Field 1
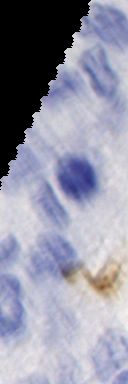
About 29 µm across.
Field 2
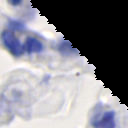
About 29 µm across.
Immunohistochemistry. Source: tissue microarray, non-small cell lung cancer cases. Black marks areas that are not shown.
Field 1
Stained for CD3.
The region was marked as tumor tissue.
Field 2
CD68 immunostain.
The field consists mainly of alveoli.